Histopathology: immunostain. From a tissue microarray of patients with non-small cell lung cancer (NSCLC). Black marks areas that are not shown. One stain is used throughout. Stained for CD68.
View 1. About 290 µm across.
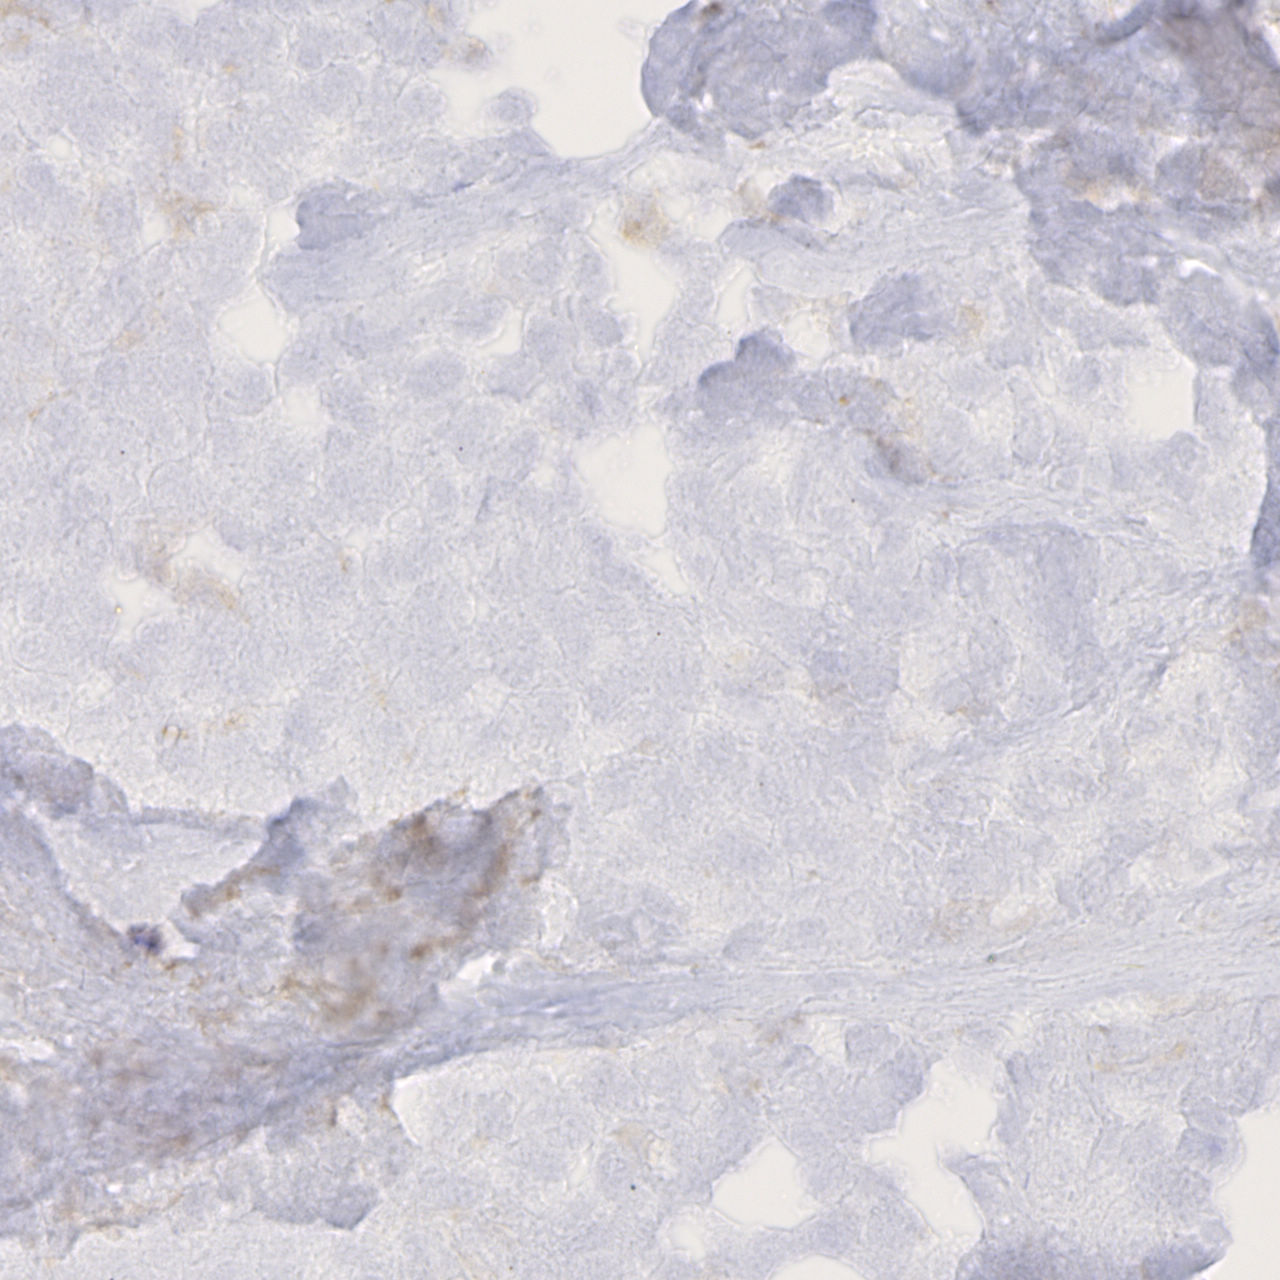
Predominantly necrotic tissue.
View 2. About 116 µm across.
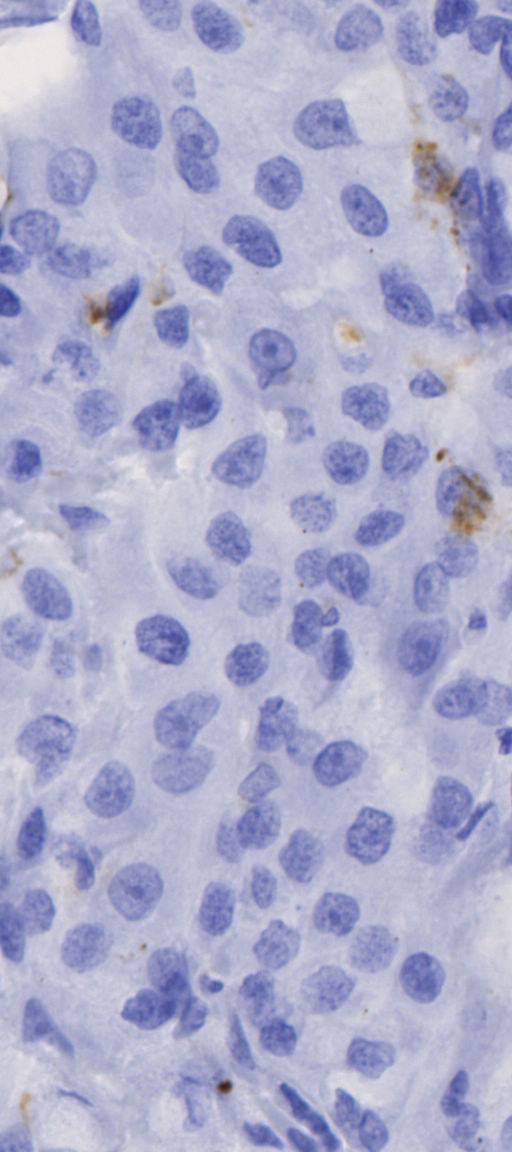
The region was marked as tumor tissue.